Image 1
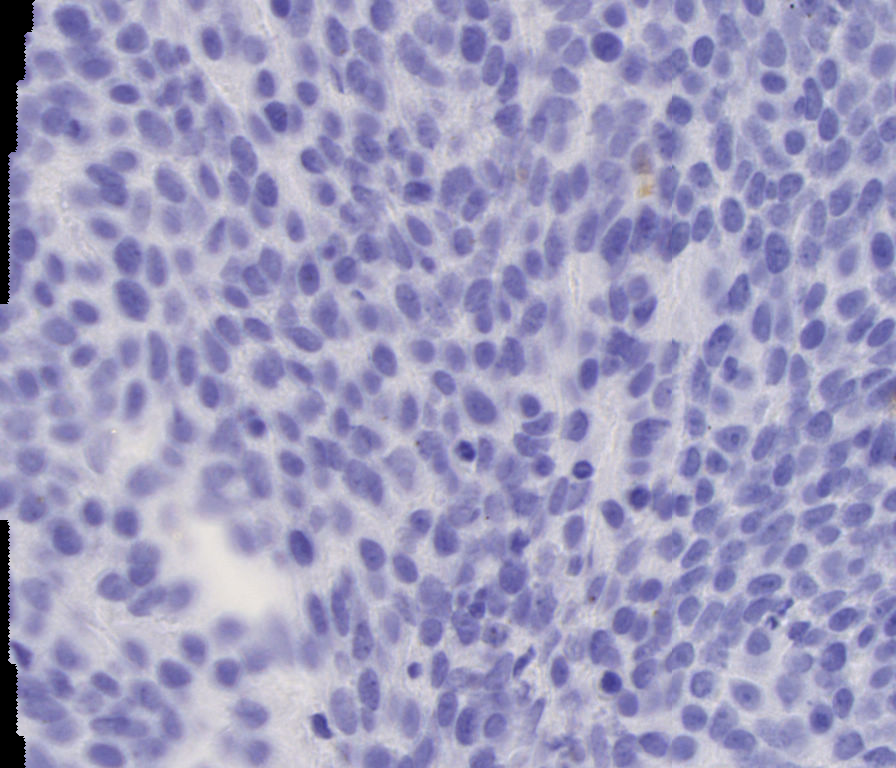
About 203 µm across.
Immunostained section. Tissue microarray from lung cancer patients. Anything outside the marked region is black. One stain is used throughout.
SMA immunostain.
Tumor cells.
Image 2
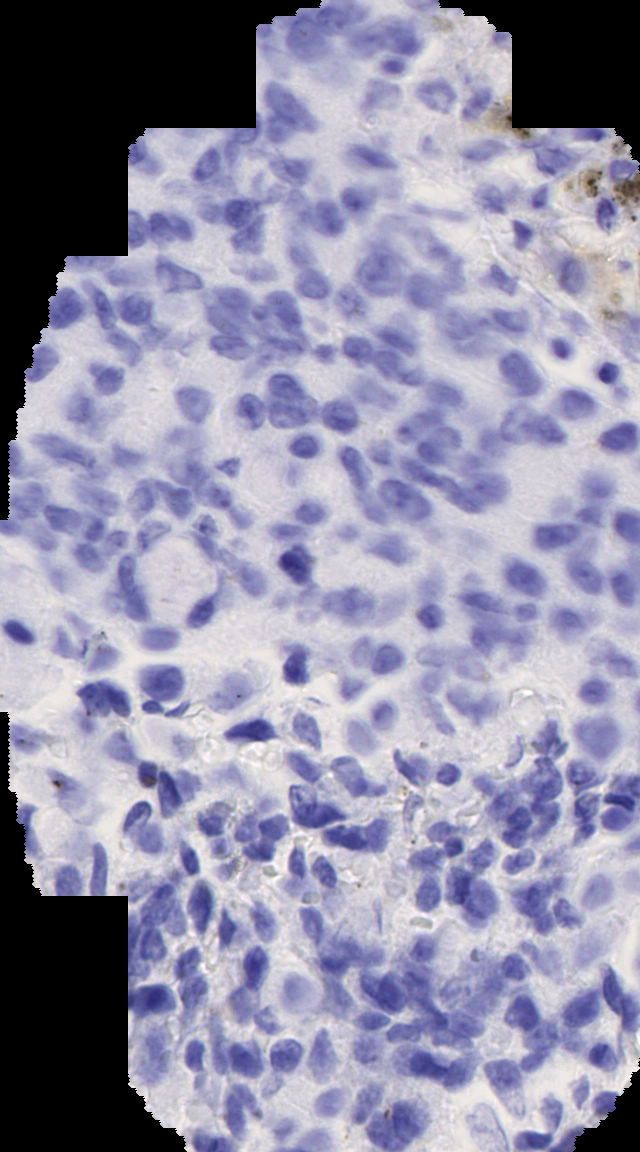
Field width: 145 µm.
Tissue type: tumor cells.
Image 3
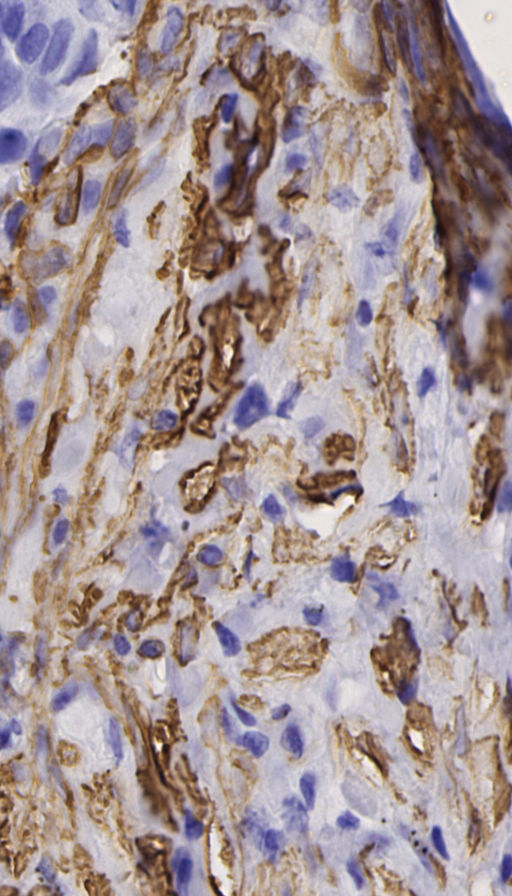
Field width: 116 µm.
The field consists mainly of stromal tissue.
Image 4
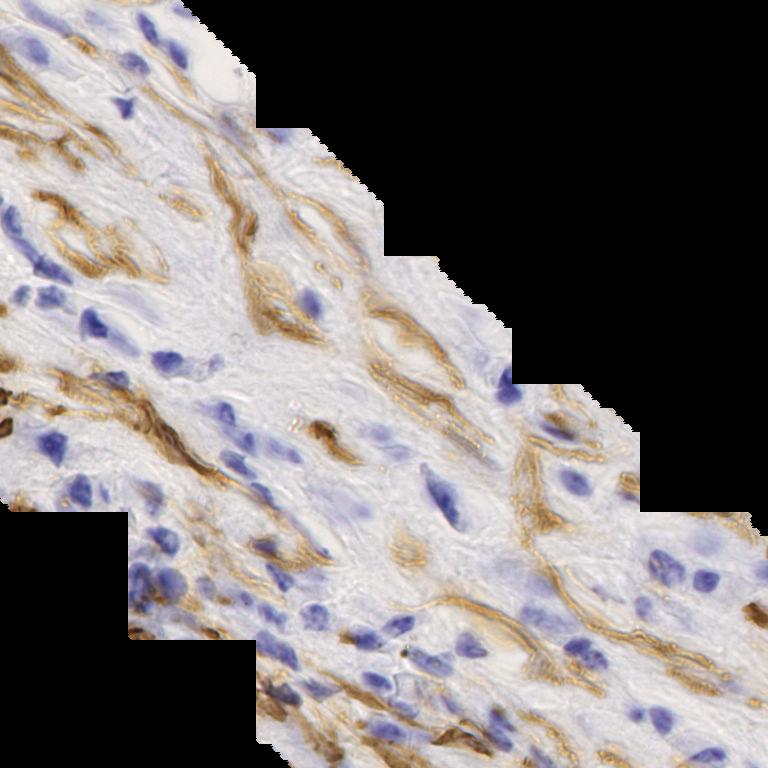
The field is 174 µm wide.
Tissue type: stromal tissue.